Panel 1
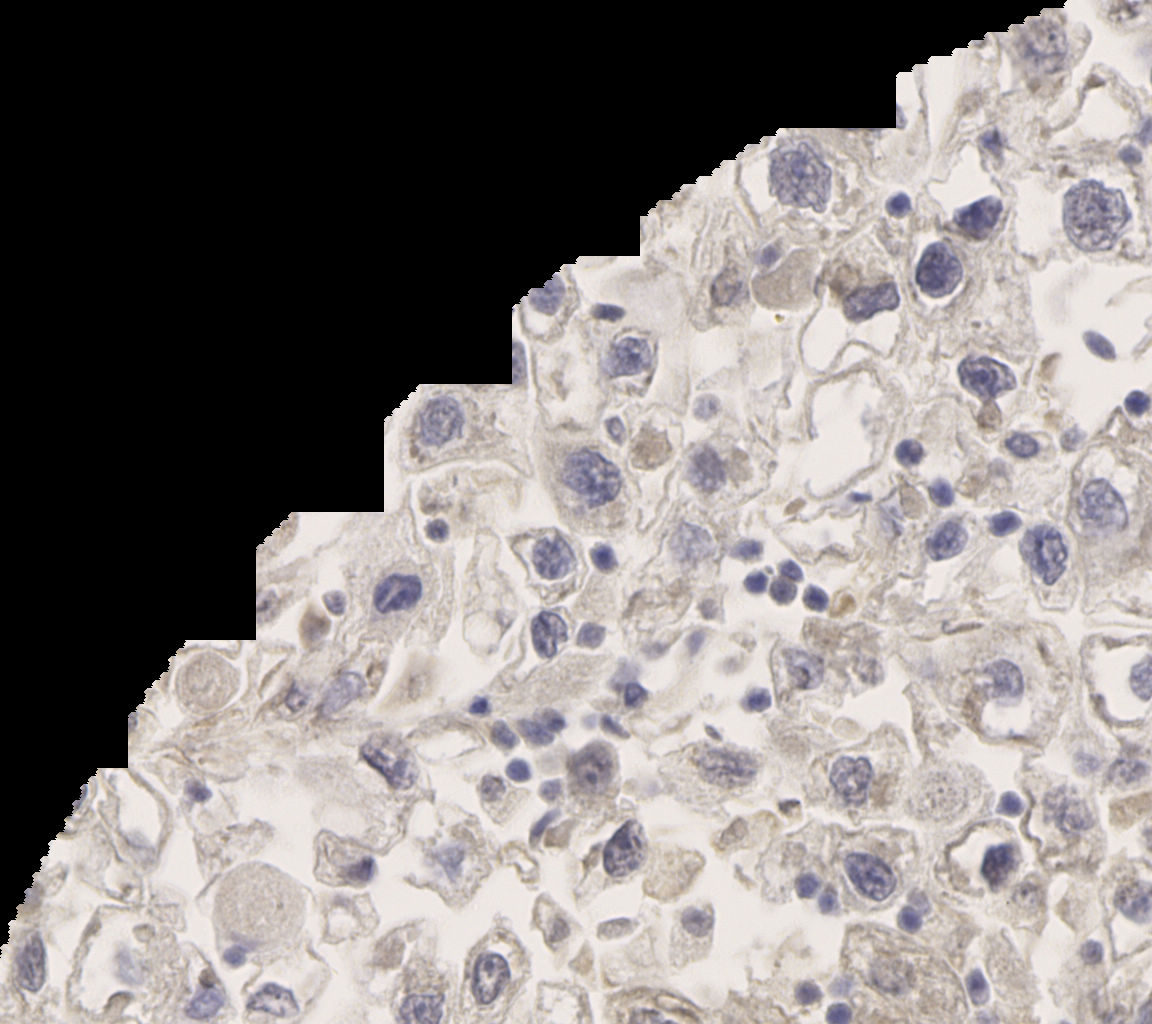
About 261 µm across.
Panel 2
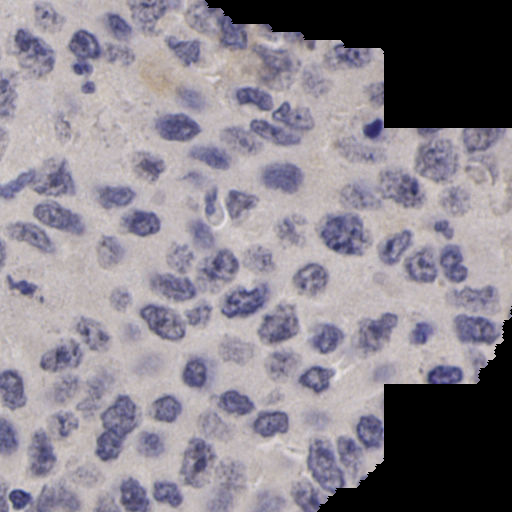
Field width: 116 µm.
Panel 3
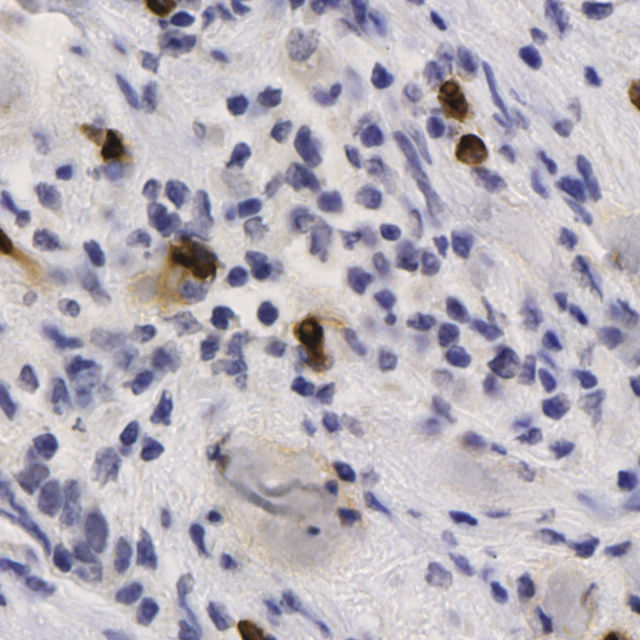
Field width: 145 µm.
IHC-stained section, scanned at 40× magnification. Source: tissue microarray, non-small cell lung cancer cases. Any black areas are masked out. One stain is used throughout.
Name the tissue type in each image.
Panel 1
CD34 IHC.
Tumor cells.
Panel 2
Tumor cells.
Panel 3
Stroma.